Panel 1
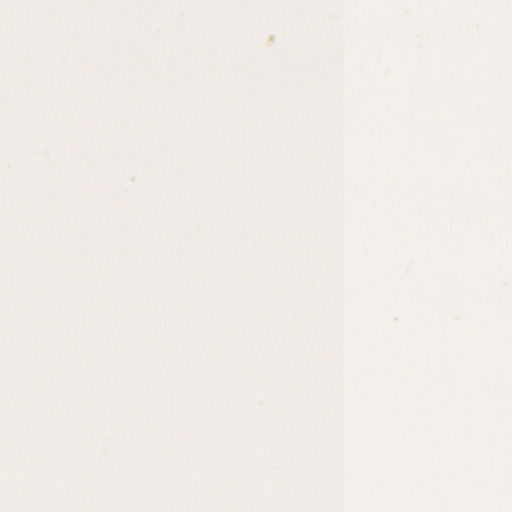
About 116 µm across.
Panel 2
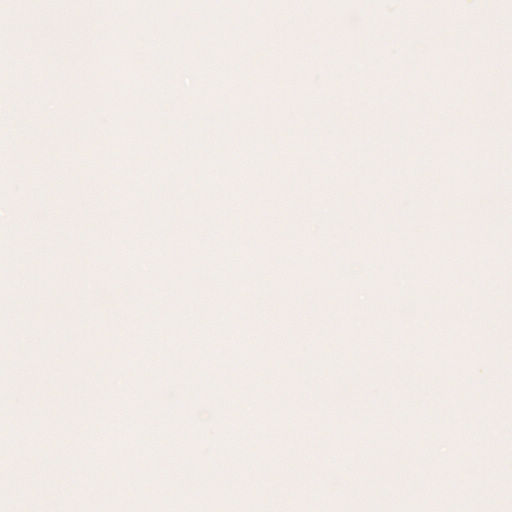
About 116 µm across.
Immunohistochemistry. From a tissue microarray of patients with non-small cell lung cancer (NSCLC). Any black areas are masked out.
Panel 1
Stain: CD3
Tissue: background
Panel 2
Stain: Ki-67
Tissue: background